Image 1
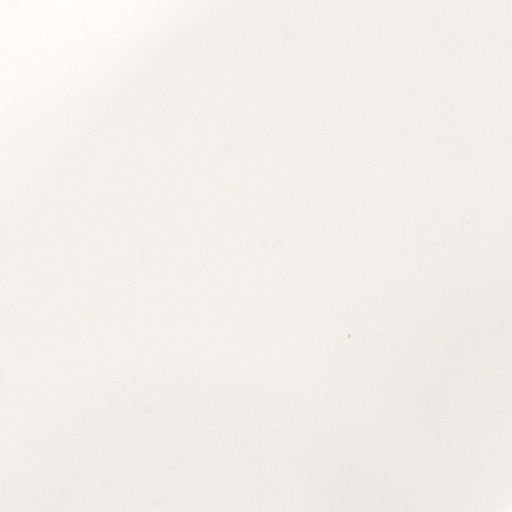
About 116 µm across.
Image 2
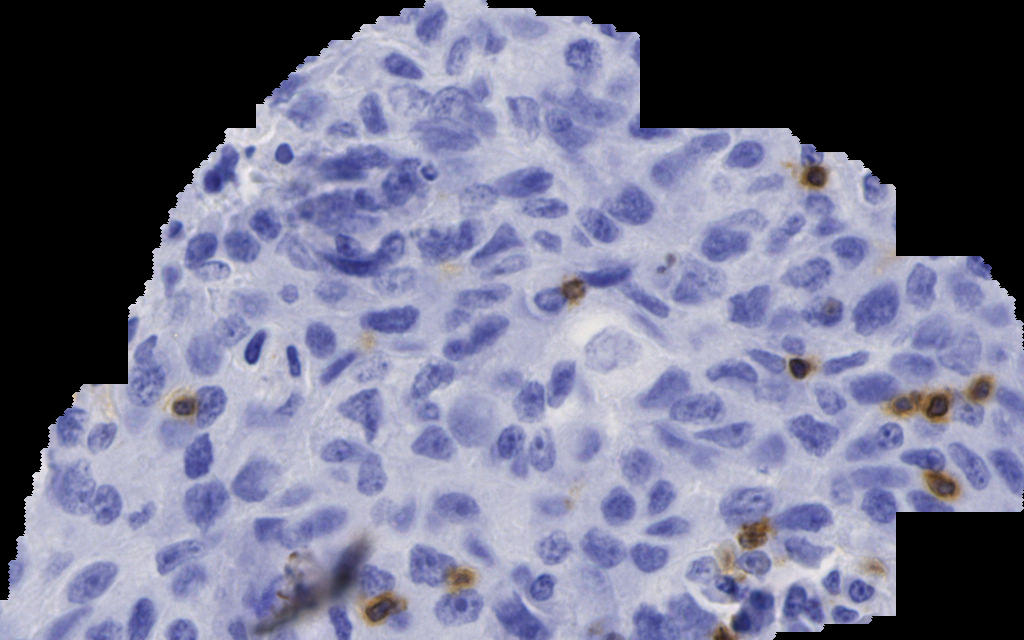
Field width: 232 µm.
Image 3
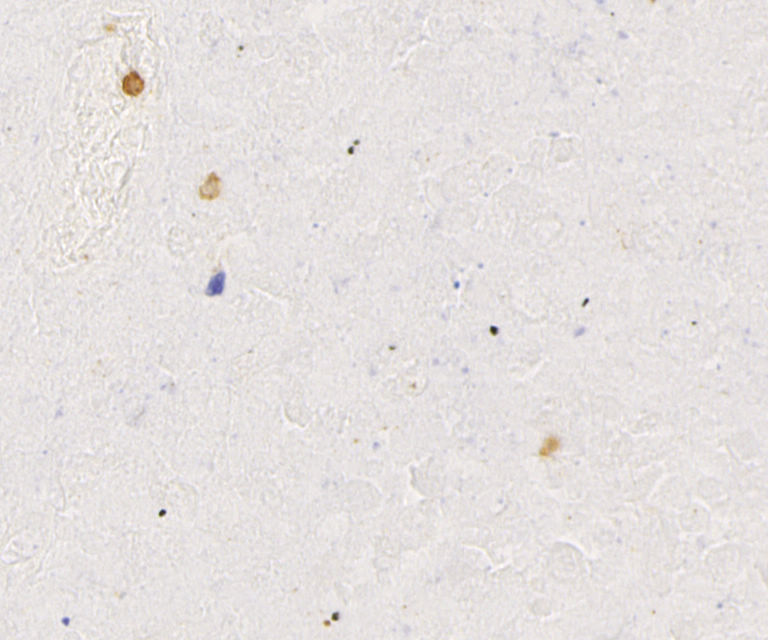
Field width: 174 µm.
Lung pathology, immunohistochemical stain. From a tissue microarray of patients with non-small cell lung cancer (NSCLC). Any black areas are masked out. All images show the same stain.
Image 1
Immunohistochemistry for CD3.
Background.
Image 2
Tissue type: tumor tissue.
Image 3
The region was marked as necrosis.